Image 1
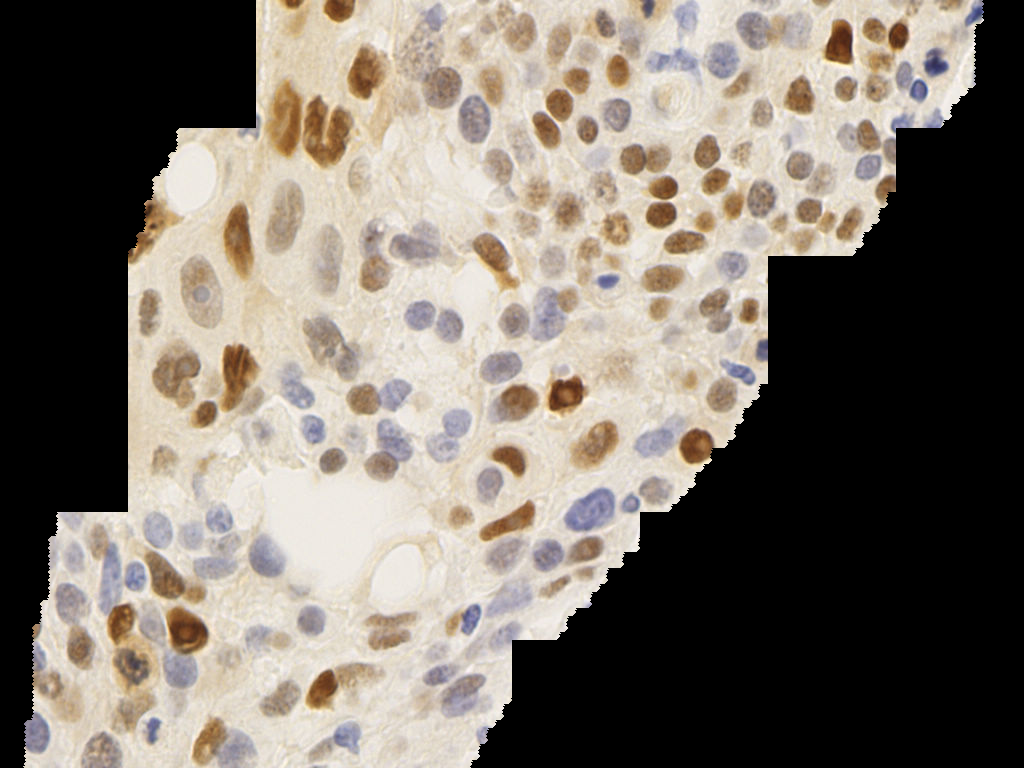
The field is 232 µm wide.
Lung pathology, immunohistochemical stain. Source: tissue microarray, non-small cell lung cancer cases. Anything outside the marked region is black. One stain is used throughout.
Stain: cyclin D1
Tissue: tumor
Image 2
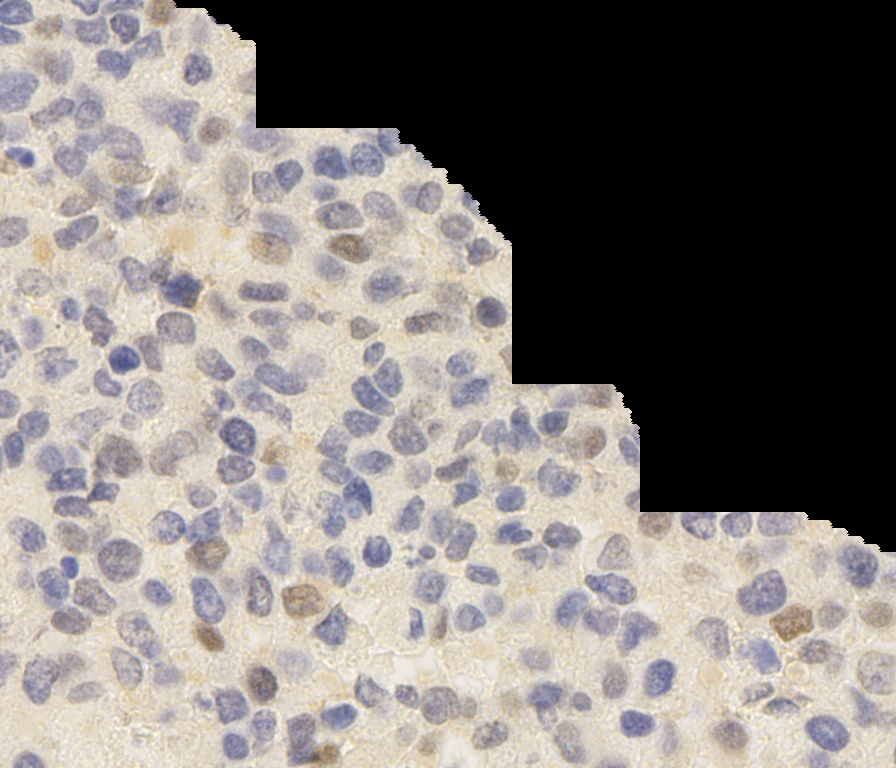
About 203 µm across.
Tissue: tumor